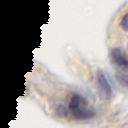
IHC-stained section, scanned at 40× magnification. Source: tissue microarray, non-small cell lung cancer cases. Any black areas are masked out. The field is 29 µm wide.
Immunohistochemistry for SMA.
Alveoli.